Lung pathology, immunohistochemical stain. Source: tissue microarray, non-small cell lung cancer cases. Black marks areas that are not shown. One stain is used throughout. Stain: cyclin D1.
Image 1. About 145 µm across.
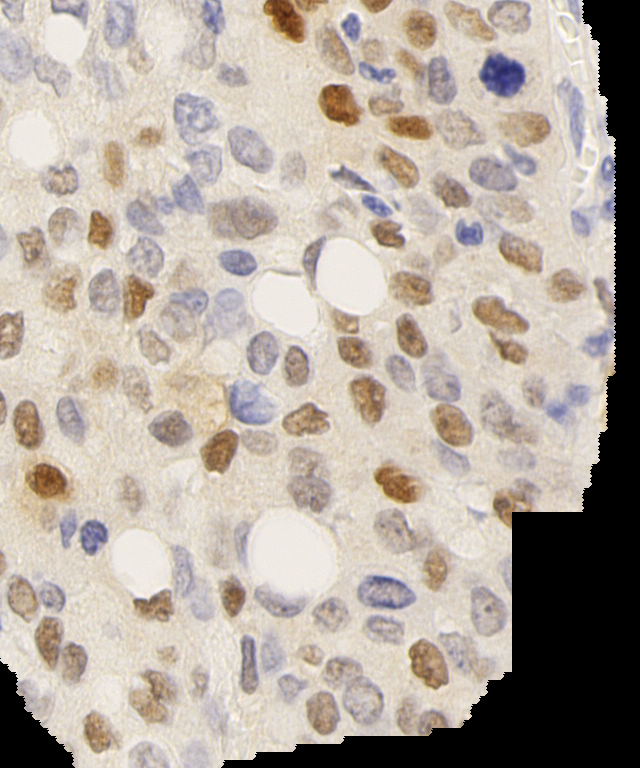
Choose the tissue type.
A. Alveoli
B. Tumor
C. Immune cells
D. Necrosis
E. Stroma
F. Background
B. Tumor
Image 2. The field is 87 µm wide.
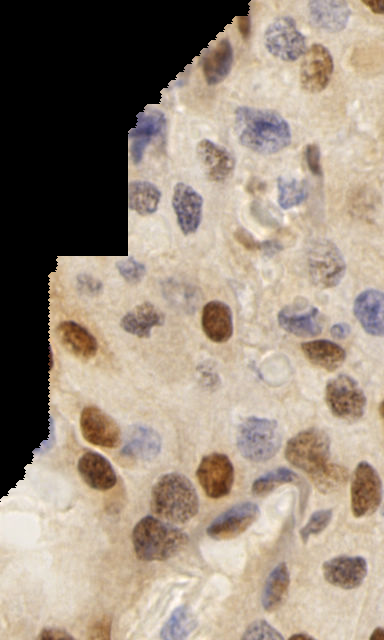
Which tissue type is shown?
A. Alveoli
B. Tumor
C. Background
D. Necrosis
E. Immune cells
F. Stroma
B. Tumor